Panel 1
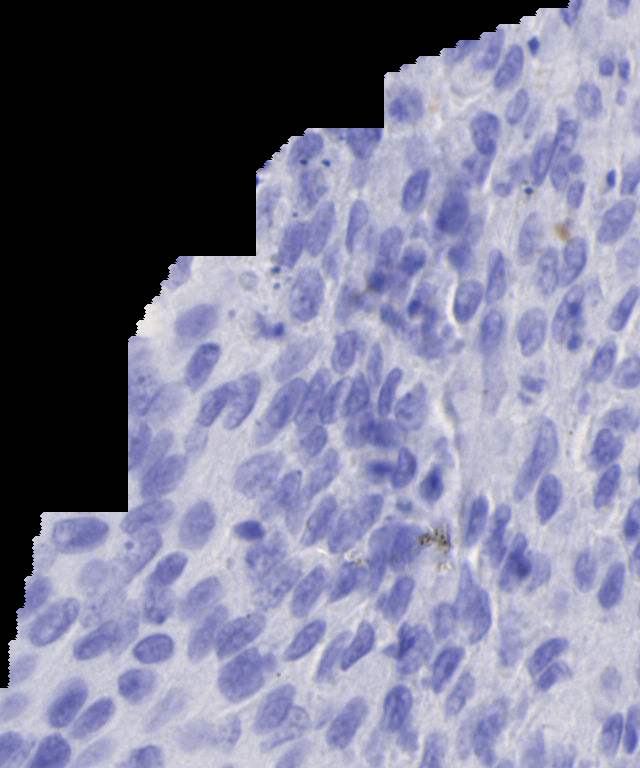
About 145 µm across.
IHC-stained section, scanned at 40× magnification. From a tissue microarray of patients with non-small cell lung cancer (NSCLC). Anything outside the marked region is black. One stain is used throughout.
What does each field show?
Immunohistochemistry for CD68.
Tumor.
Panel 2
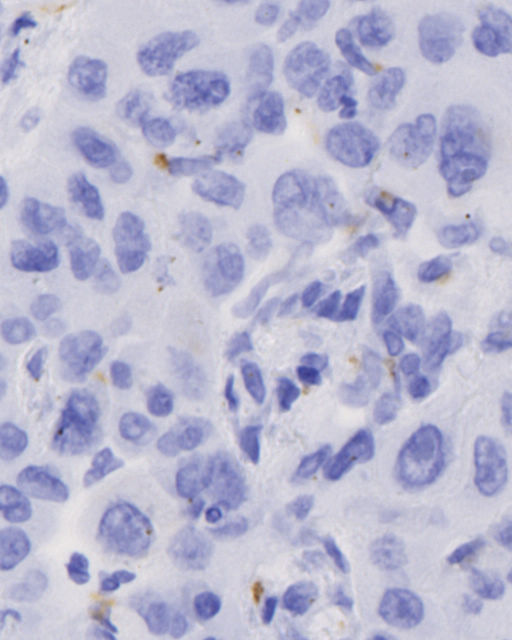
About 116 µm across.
Tumor.
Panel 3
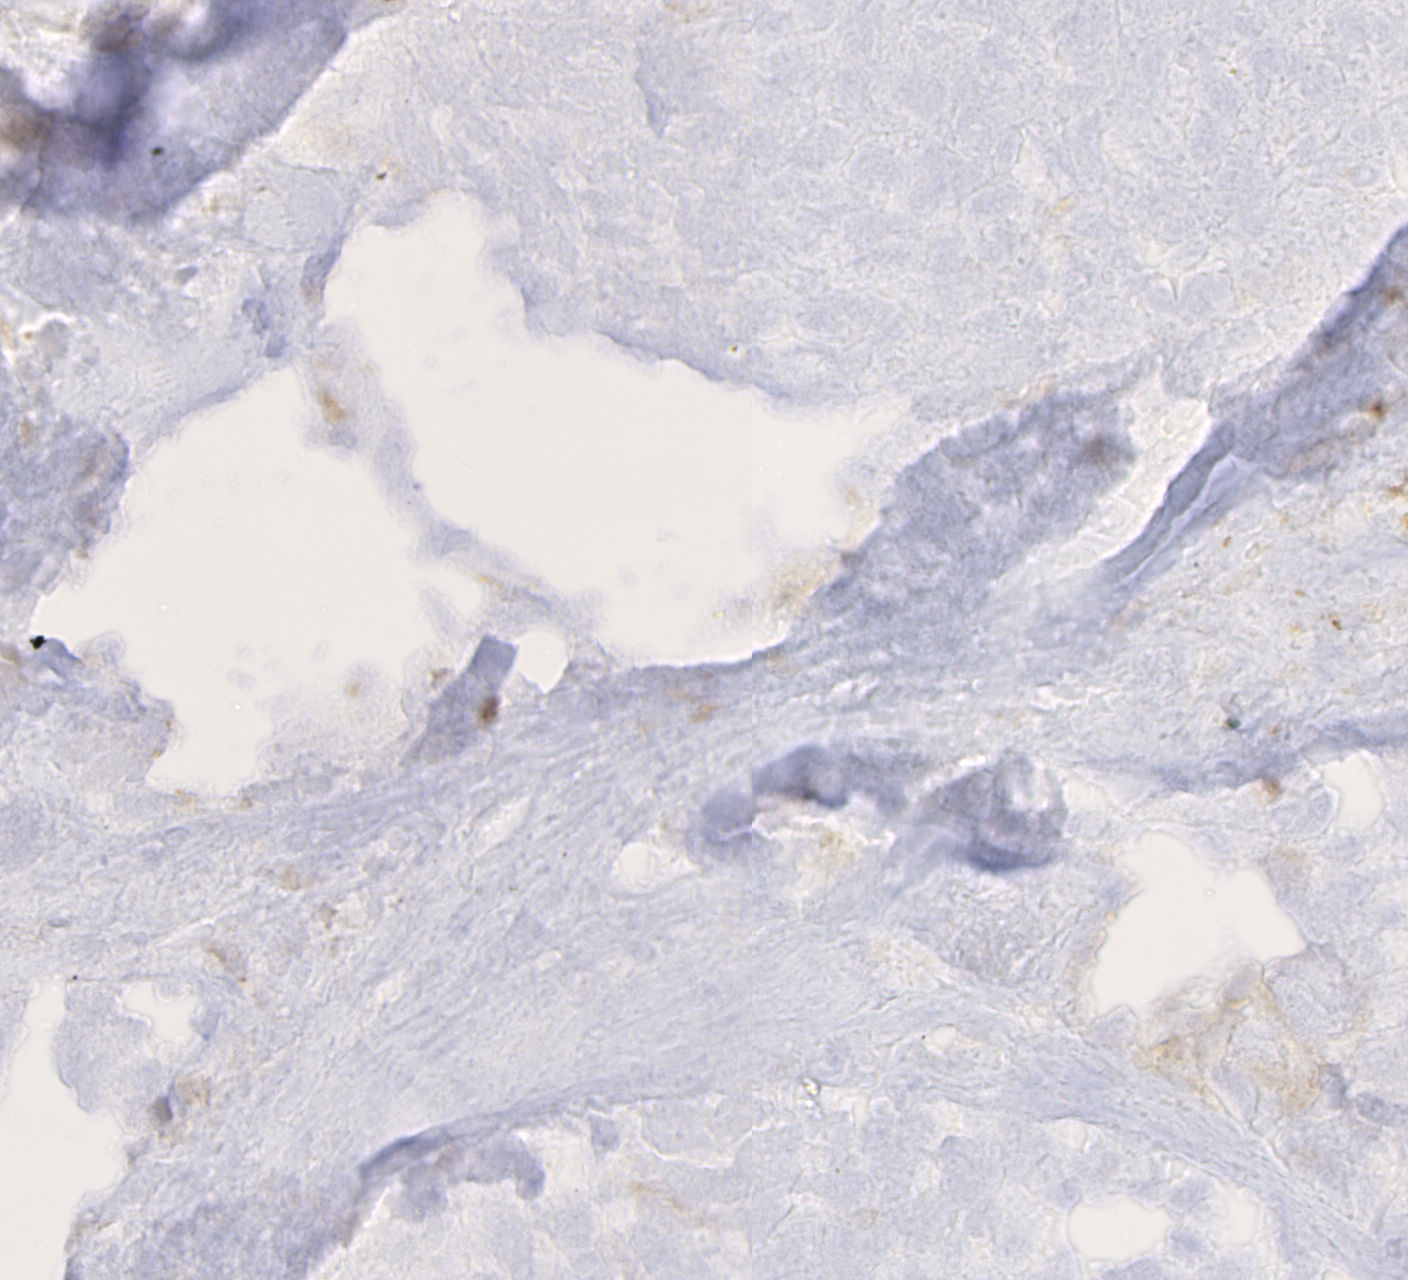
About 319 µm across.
Necrosis.